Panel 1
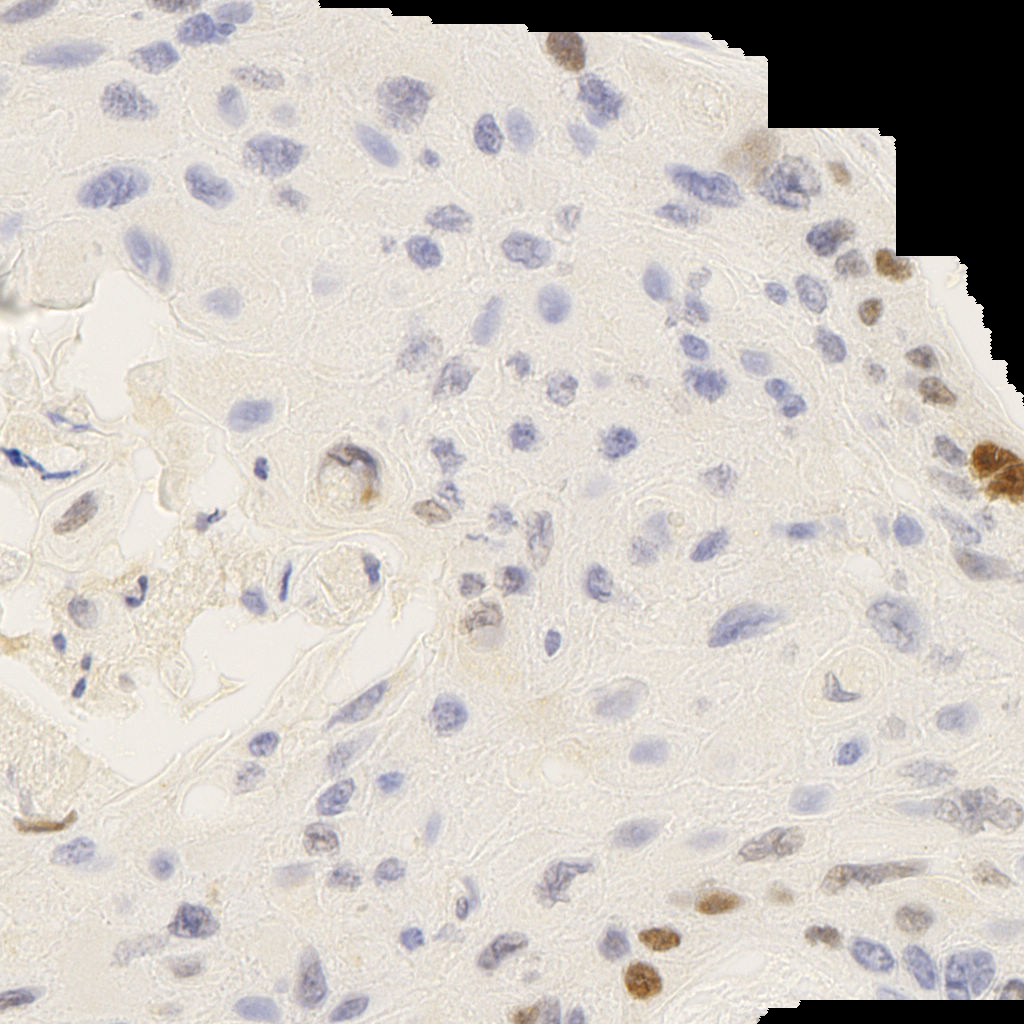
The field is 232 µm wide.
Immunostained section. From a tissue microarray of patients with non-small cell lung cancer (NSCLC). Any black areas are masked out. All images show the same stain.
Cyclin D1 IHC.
{"tissue": "tumor"}
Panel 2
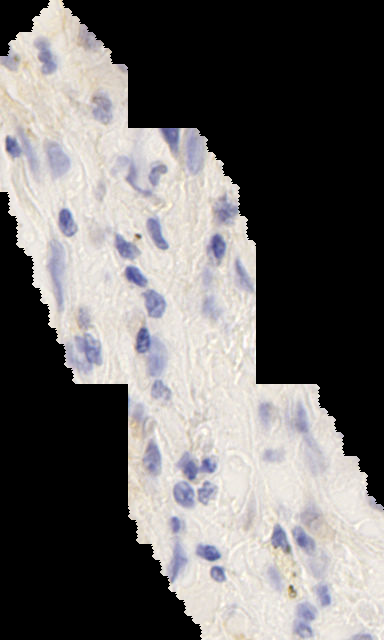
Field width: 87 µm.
{"tissue": "stroma"}
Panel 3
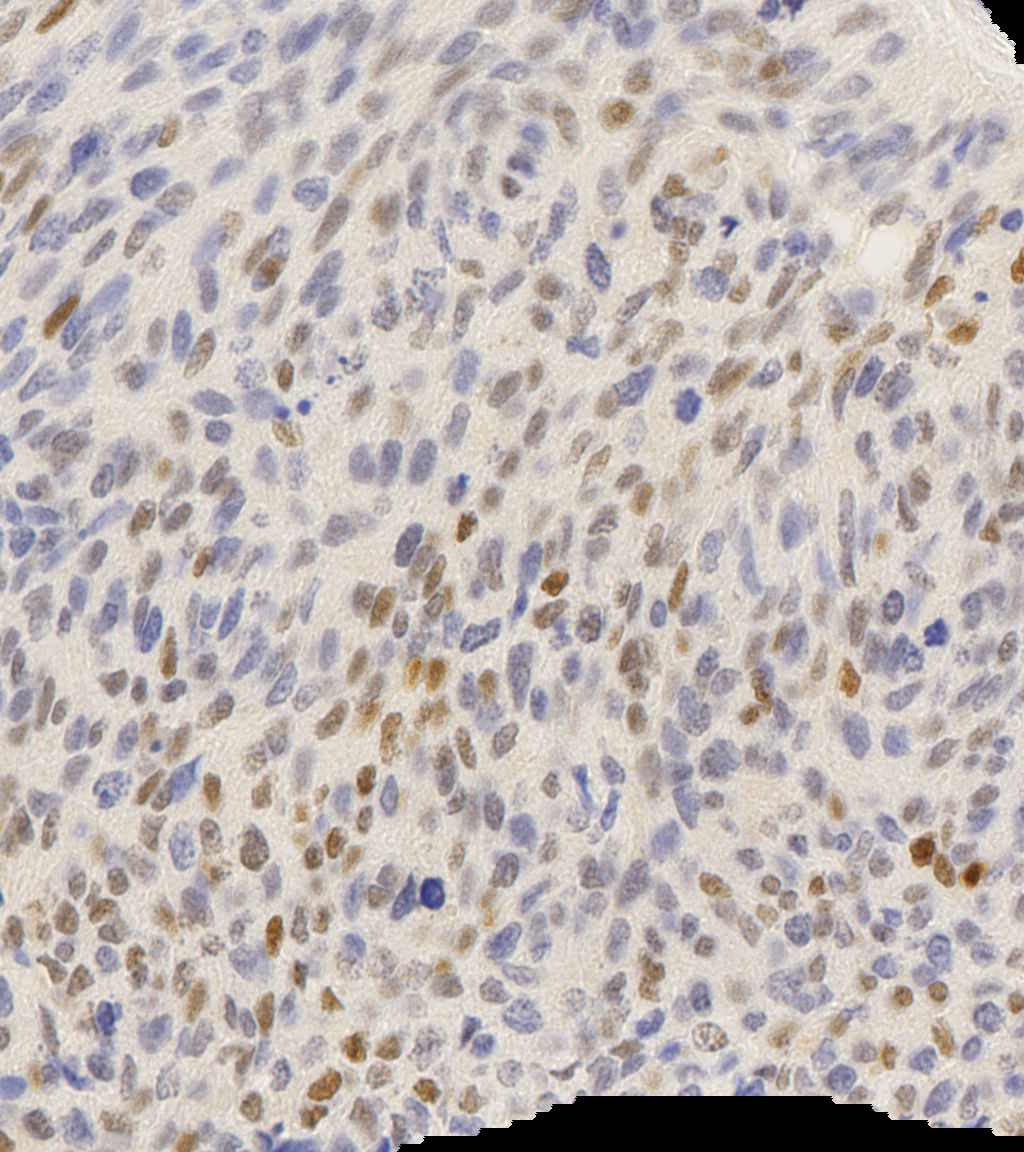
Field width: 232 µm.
{"tissue": "tumor"}